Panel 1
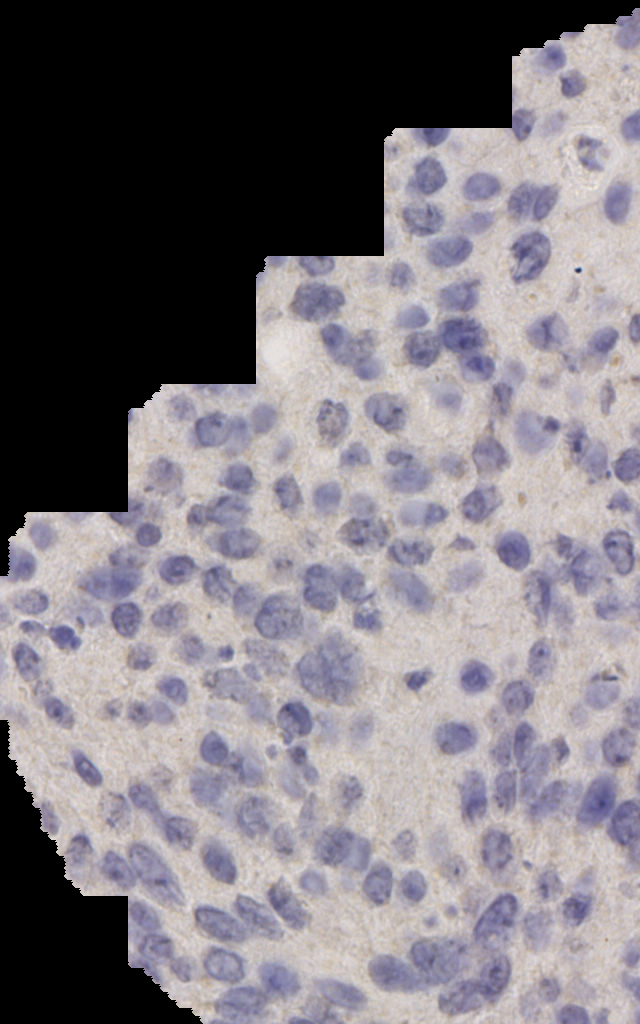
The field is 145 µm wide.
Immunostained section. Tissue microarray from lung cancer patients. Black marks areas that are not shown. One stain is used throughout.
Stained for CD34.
The field consists mainly of tumor.
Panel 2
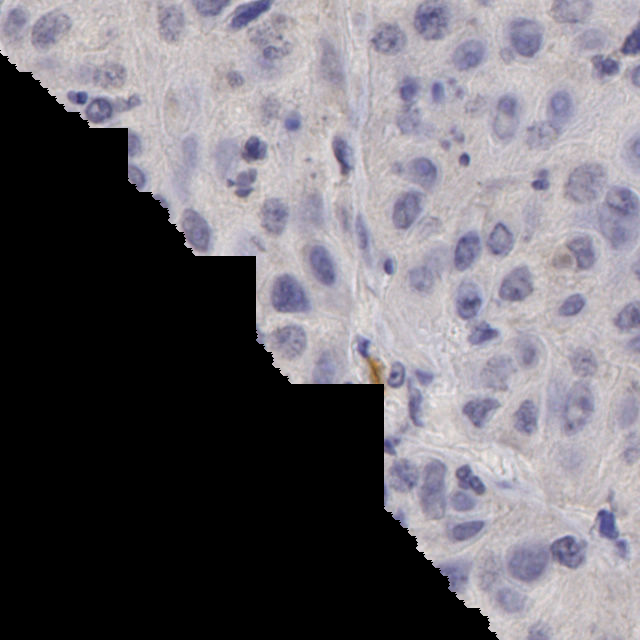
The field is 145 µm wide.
Predominantly tumor.